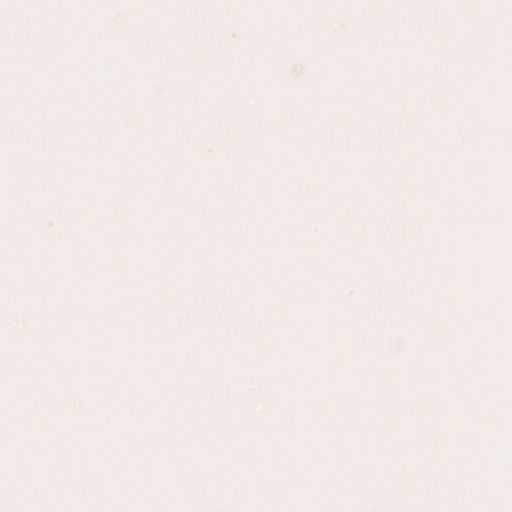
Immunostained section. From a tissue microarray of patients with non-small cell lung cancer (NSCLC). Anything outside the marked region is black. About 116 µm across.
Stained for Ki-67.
Background.